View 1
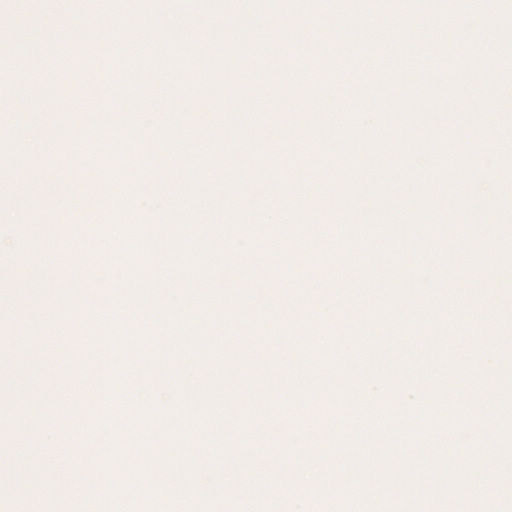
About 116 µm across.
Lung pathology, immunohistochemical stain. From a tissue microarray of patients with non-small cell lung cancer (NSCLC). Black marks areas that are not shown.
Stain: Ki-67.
Tissue type: background.
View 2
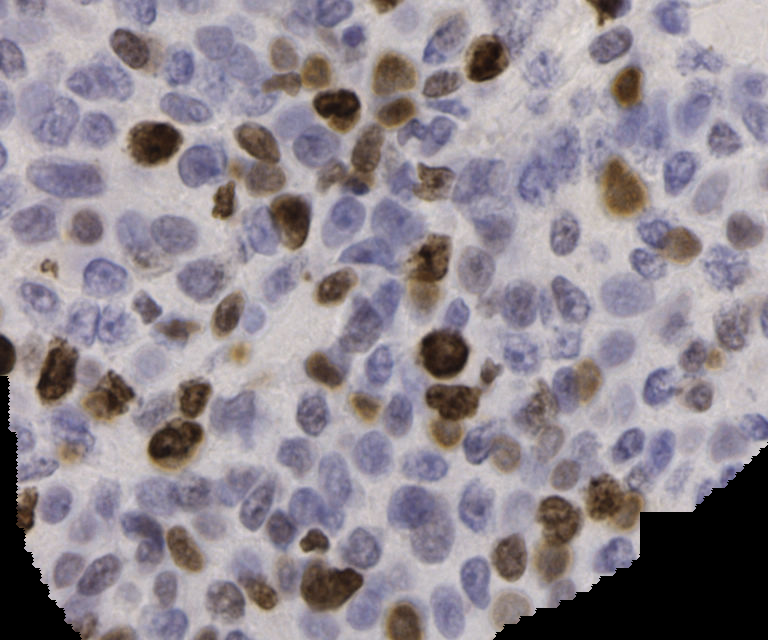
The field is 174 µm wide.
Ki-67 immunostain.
The field consists mainly of tumor.
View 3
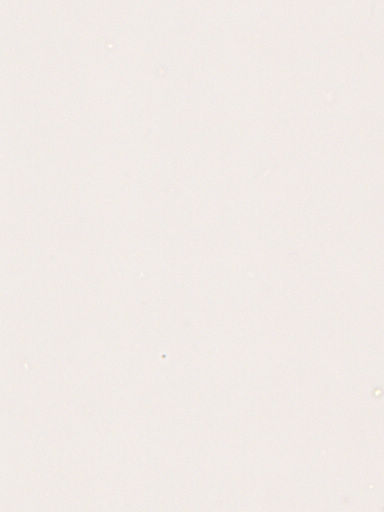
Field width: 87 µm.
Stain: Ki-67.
Labeled "background".
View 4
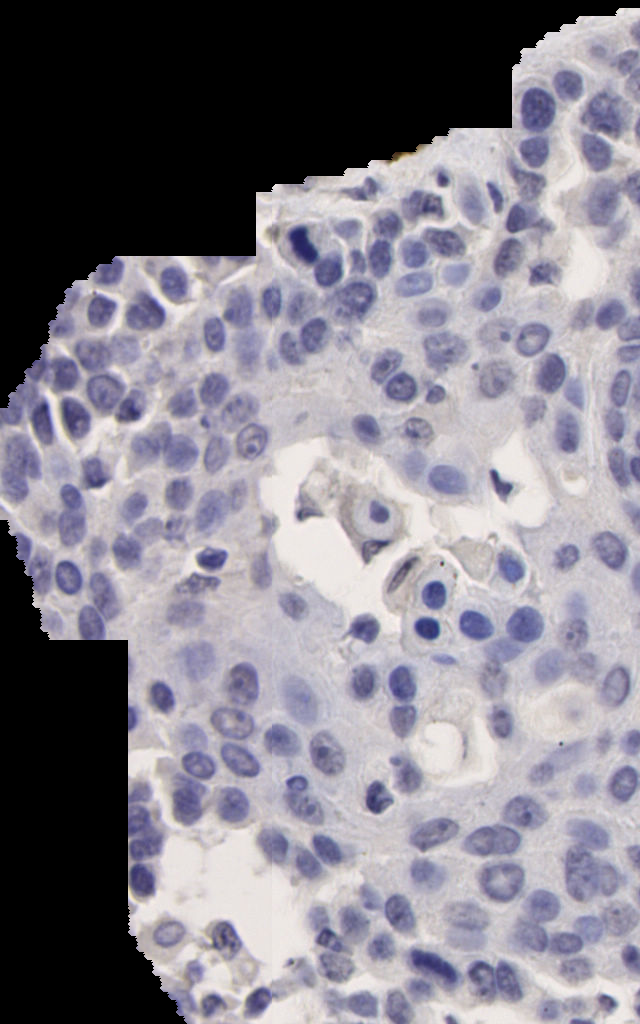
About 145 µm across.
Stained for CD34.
Tumor.
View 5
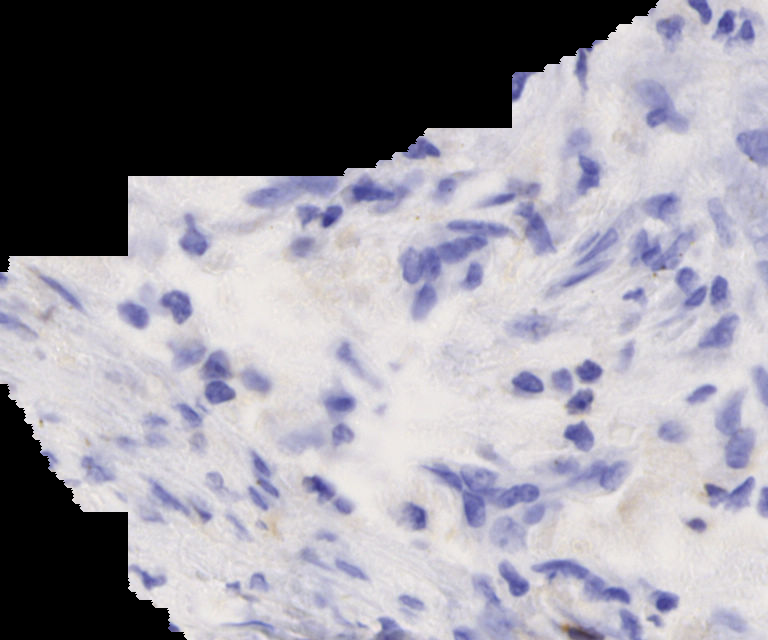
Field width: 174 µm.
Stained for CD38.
Predominantly stroma.
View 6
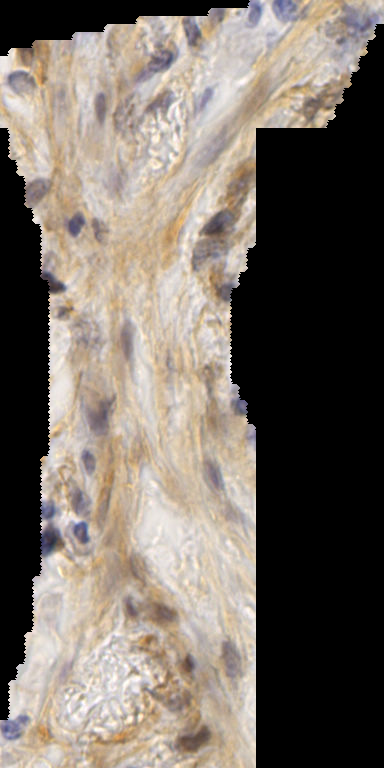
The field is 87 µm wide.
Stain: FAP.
Predominantly stroma.